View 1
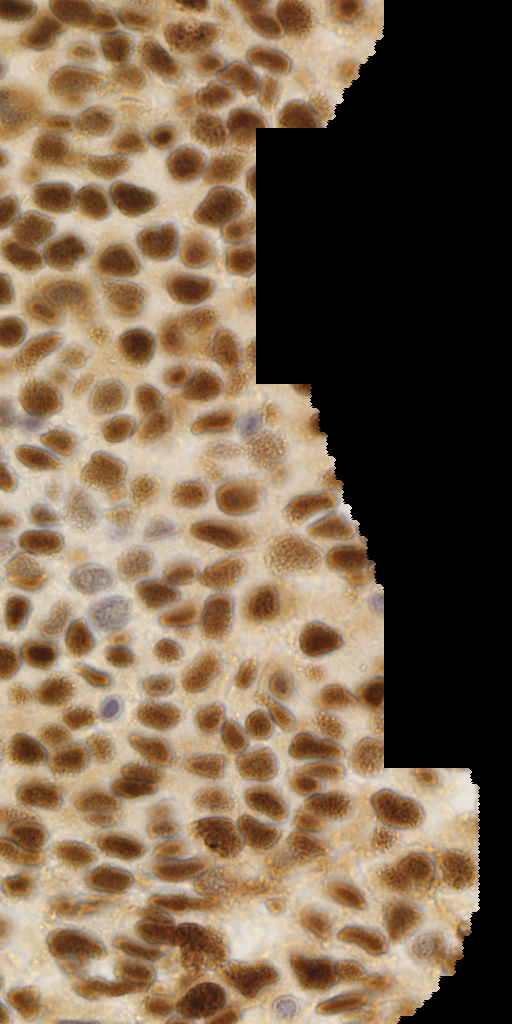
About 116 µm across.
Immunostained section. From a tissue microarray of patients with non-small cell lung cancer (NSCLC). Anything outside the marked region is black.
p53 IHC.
The region was marked as tumor tissue.
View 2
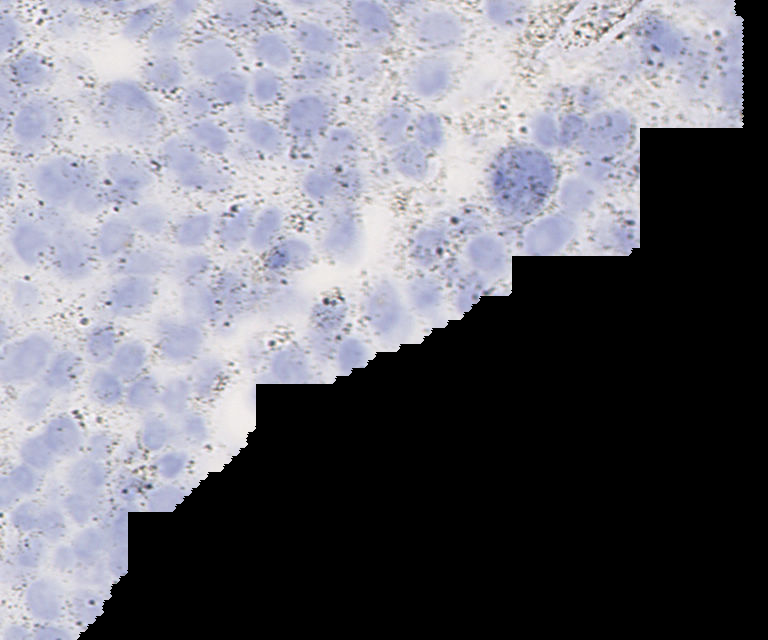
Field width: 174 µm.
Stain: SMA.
The region was marked as tumor tissue.